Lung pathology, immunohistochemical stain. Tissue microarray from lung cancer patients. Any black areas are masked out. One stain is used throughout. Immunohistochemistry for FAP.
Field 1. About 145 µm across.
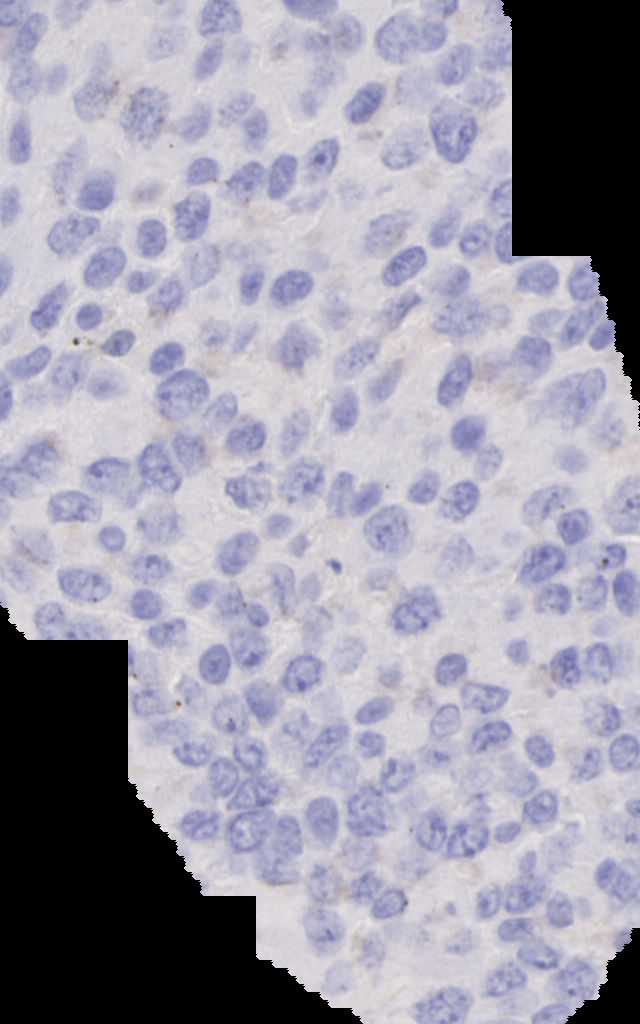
Tissue: tumor
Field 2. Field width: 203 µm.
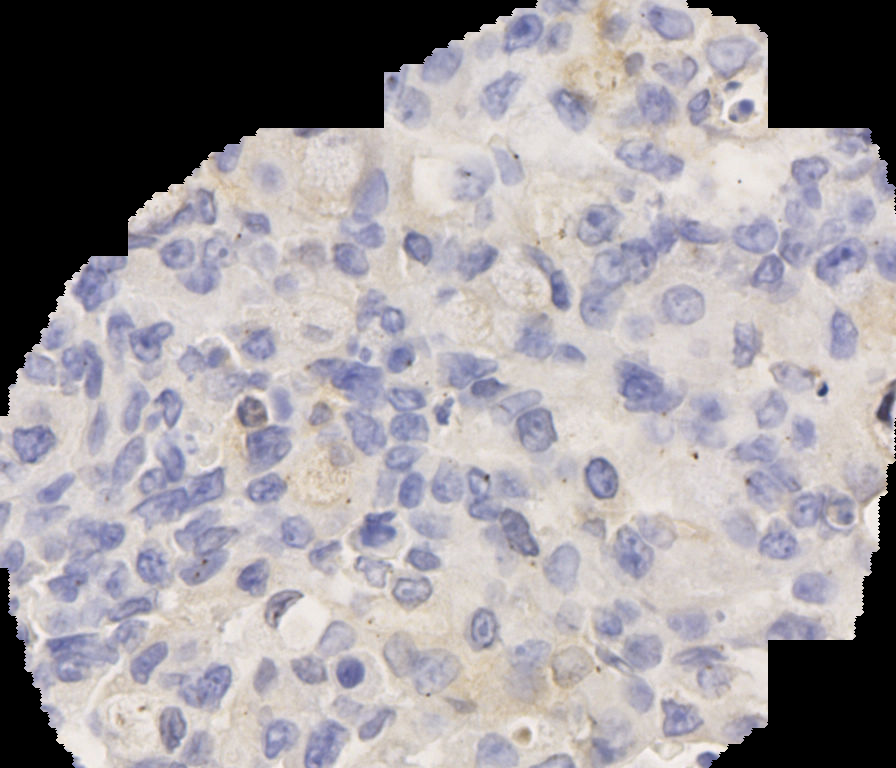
Tissue: tumor